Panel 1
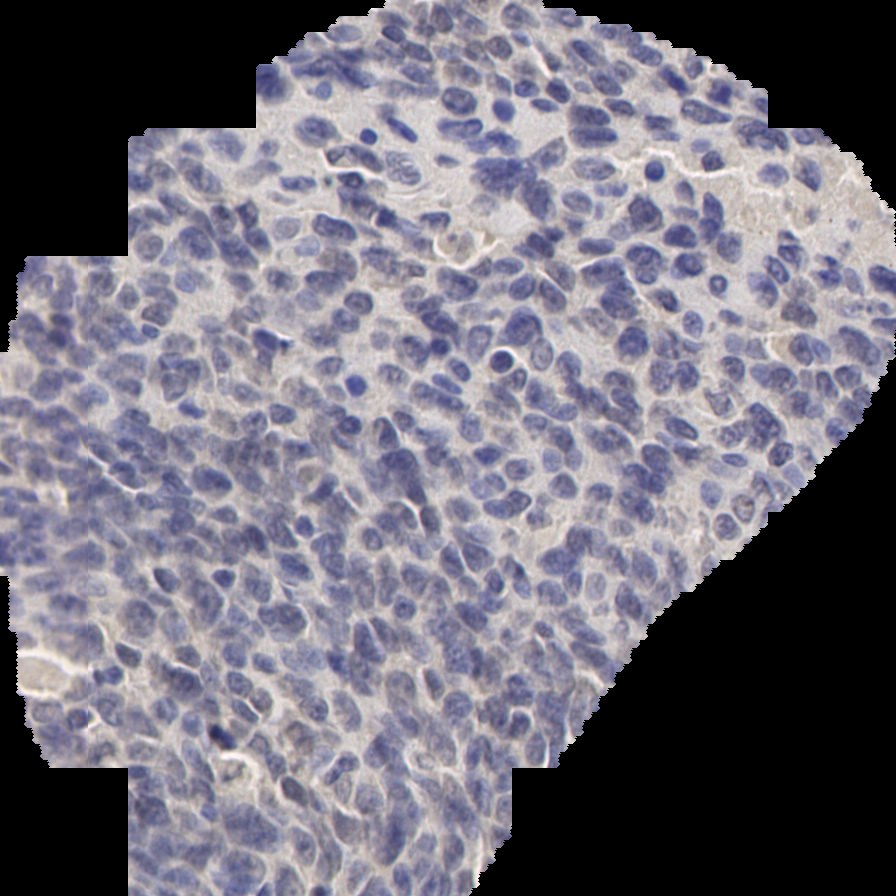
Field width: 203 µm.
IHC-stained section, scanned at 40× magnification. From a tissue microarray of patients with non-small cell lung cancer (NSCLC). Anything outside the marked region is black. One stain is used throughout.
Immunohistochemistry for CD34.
Predominantly tumor tissue.
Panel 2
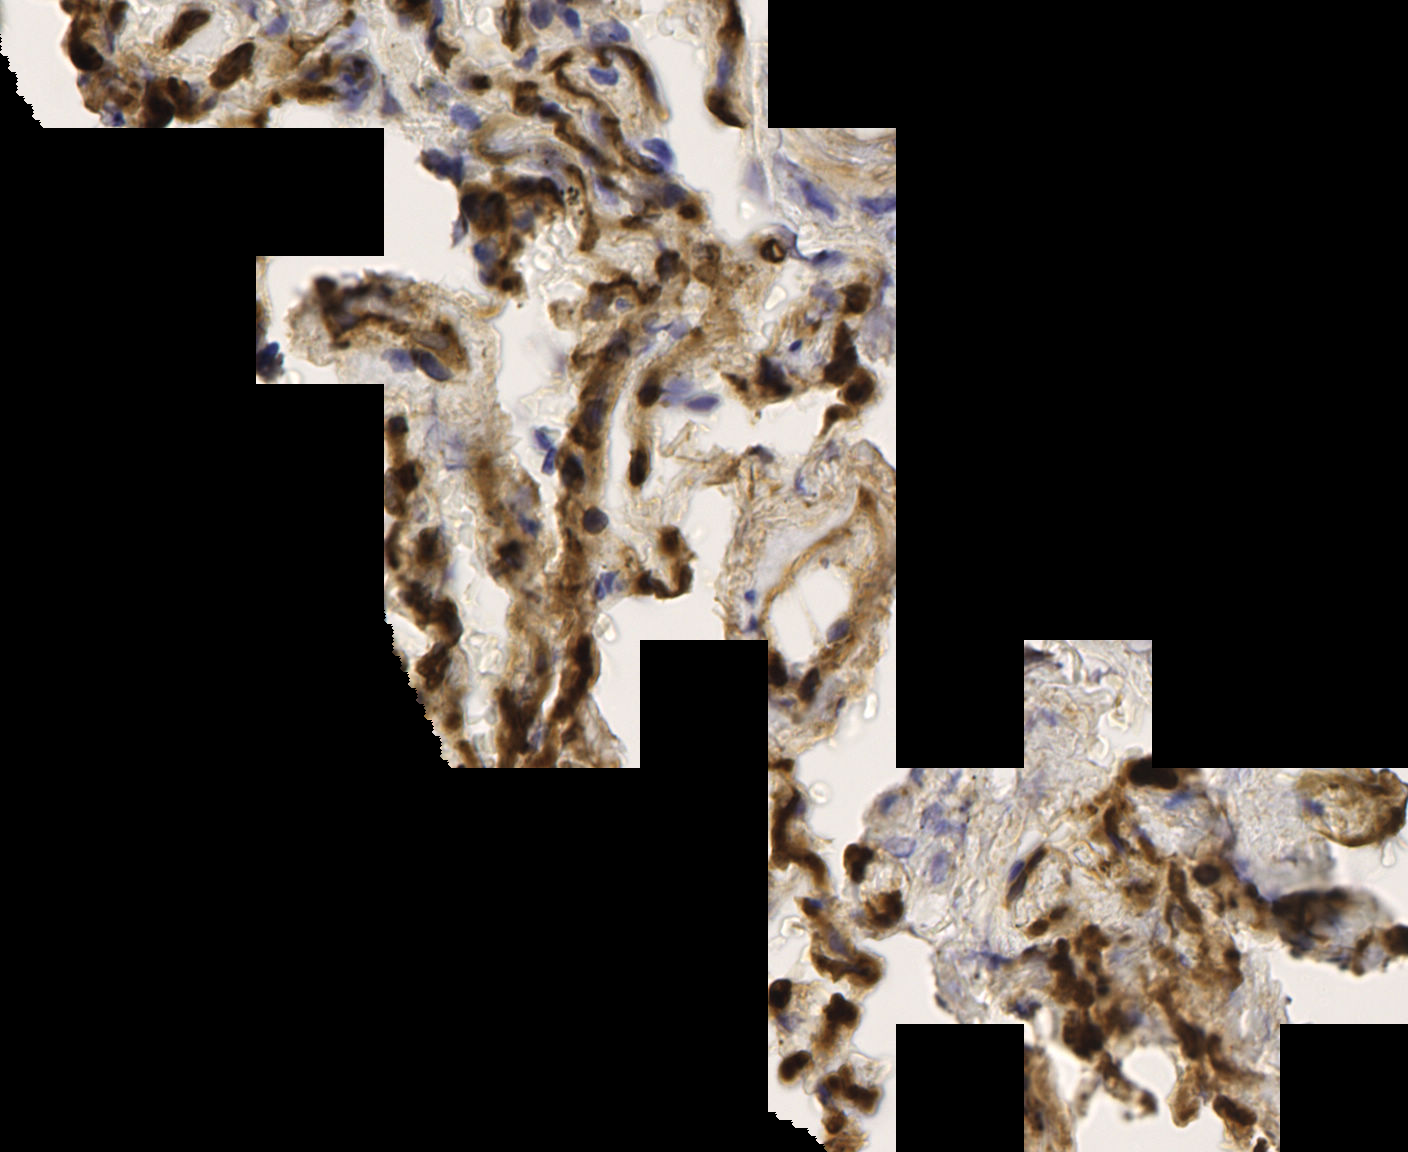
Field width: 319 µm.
Alveoli.